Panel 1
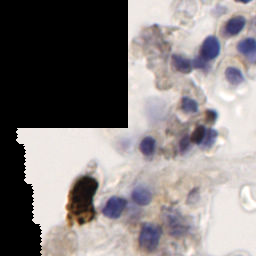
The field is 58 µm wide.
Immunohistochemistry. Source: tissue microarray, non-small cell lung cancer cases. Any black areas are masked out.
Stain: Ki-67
Tissue: alveoli
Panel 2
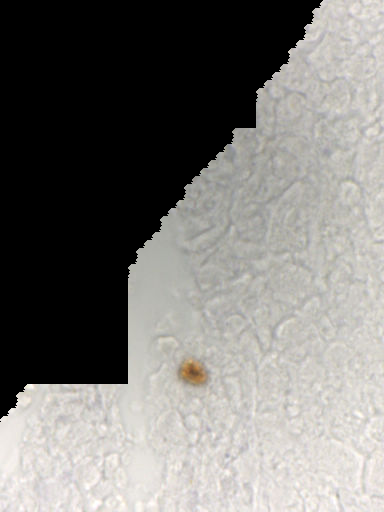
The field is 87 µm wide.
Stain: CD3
Tissue: necrosis
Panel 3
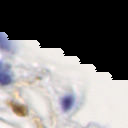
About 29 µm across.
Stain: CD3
Tissue: alveoli